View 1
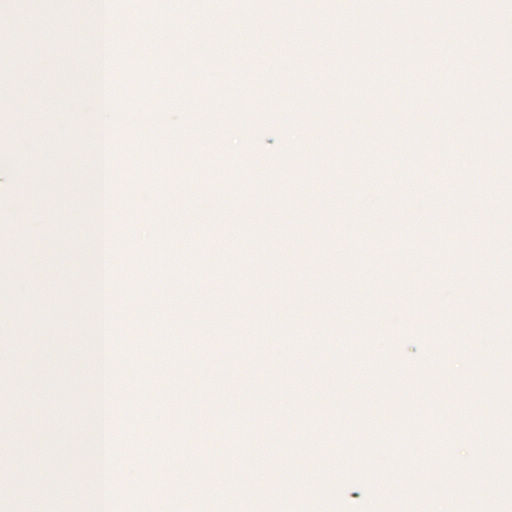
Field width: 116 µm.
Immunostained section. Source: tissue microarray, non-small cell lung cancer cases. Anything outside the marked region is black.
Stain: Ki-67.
Tissue type: background.
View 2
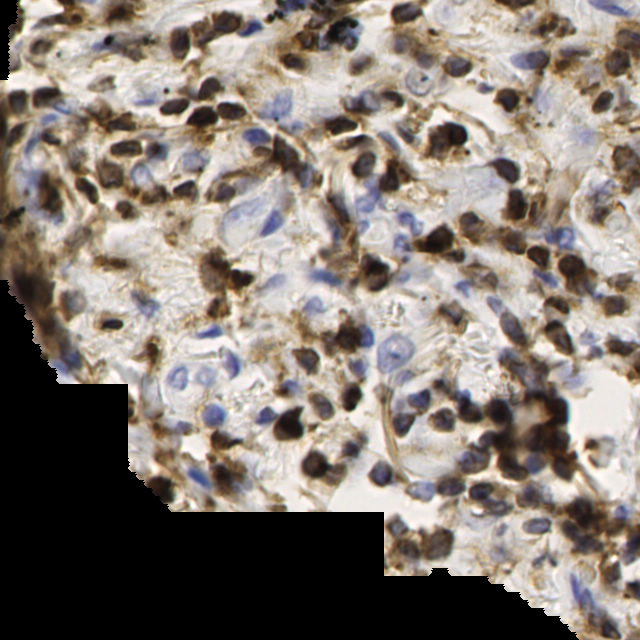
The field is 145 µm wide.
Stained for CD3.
Tissue type: immune cells.
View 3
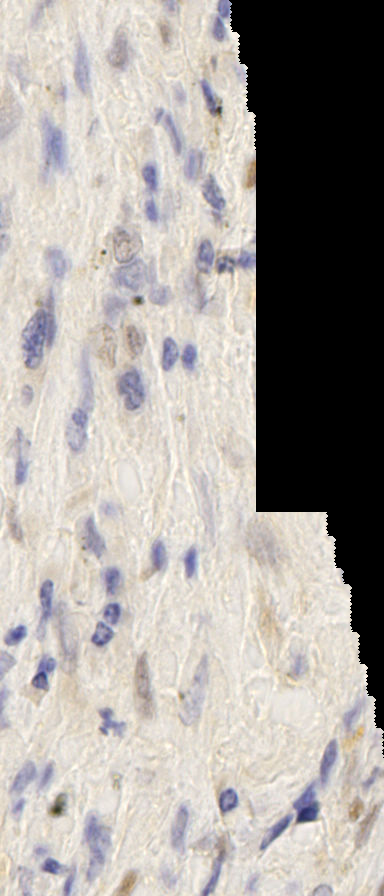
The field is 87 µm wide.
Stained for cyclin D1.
Stroma.